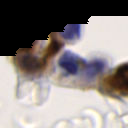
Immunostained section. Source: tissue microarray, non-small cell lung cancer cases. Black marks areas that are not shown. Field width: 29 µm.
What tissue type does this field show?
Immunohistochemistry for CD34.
Alveoli.